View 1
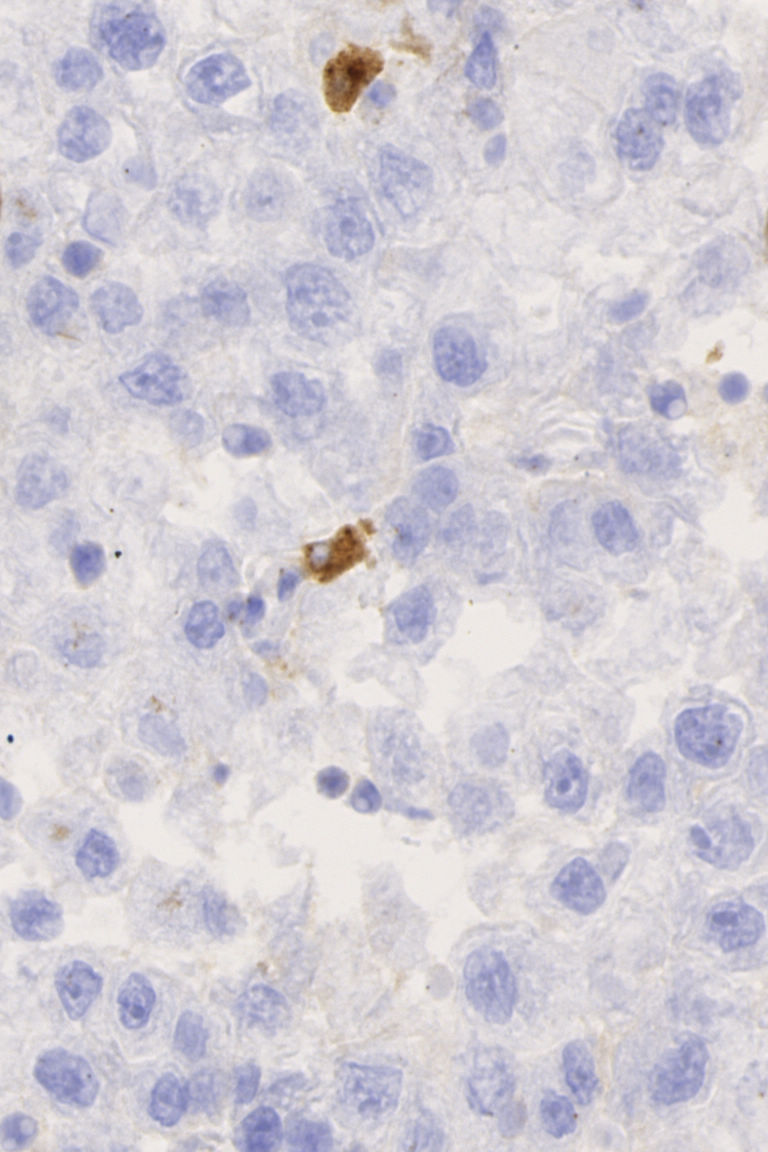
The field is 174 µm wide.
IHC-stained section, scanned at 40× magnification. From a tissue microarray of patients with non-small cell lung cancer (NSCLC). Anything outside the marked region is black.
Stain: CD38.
The region was marked as tumor cells.
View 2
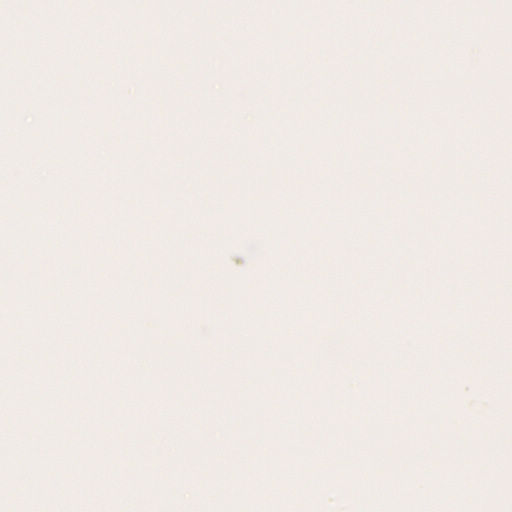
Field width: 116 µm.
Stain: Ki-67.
Tissue type: background.
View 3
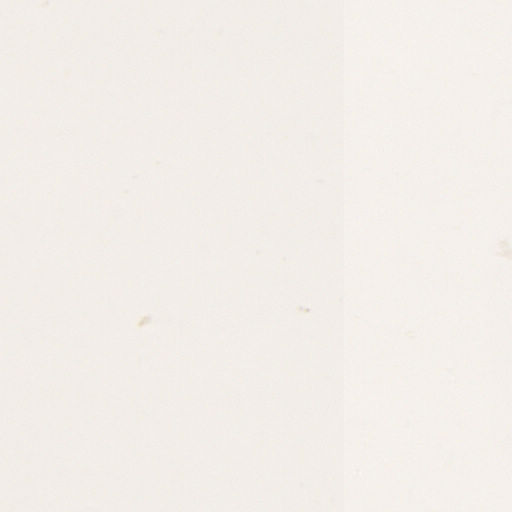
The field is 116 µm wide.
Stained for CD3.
Labeled "background".
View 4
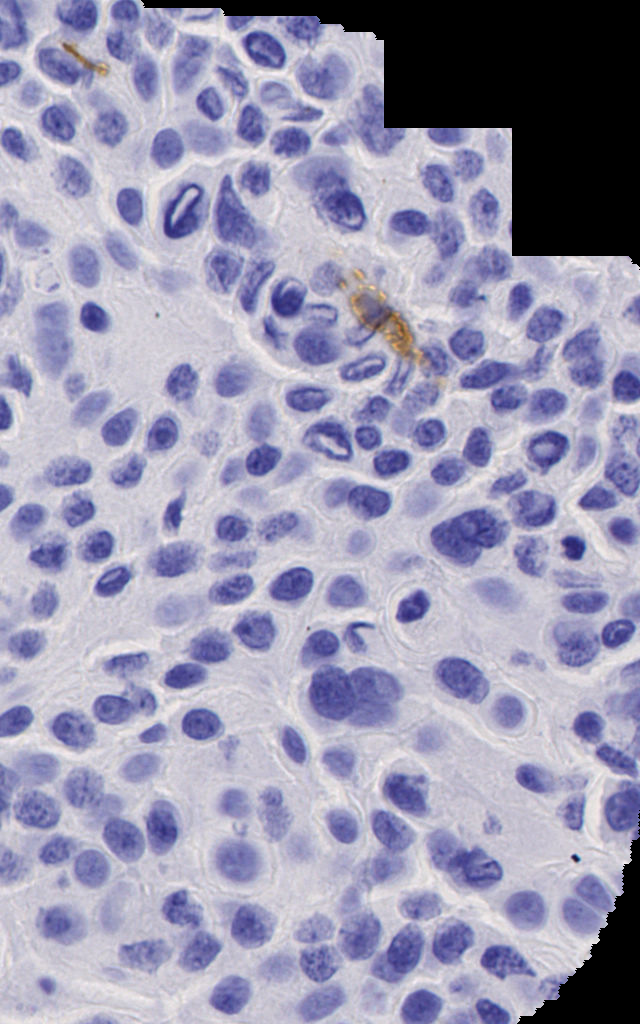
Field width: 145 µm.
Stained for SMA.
This field shows tumor cells.